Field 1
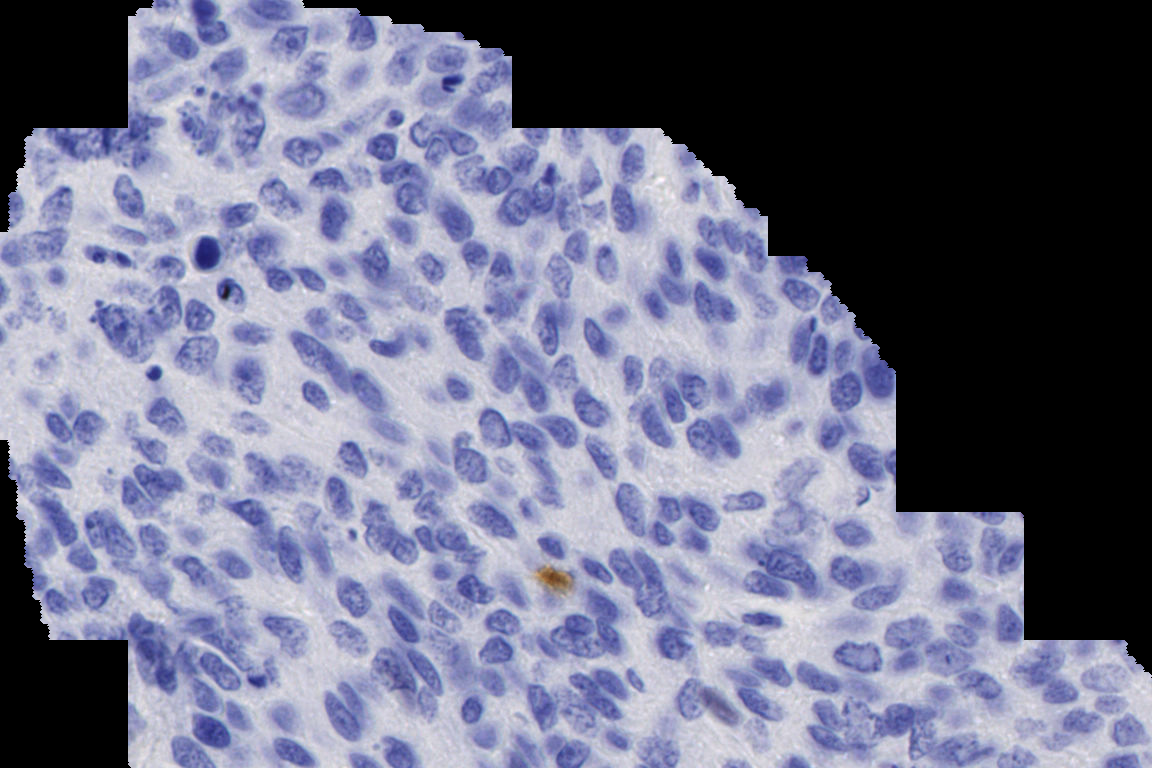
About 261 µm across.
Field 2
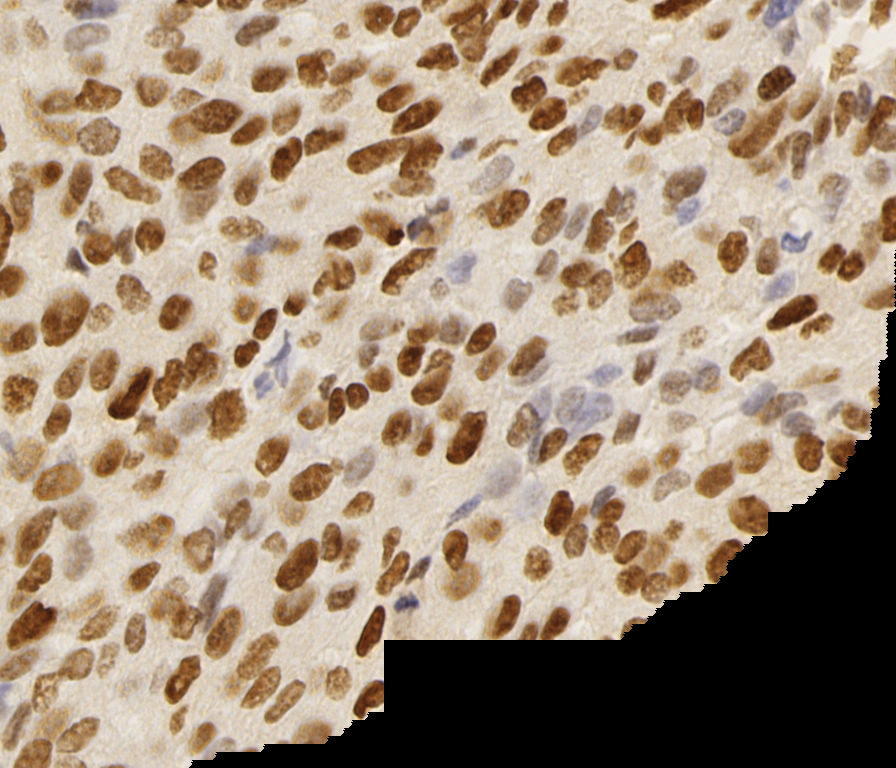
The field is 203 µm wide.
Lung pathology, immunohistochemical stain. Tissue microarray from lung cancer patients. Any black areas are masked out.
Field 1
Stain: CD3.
Tissue type: tumor tissue.
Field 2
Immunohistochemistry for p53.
Predominantly tumor tissue.